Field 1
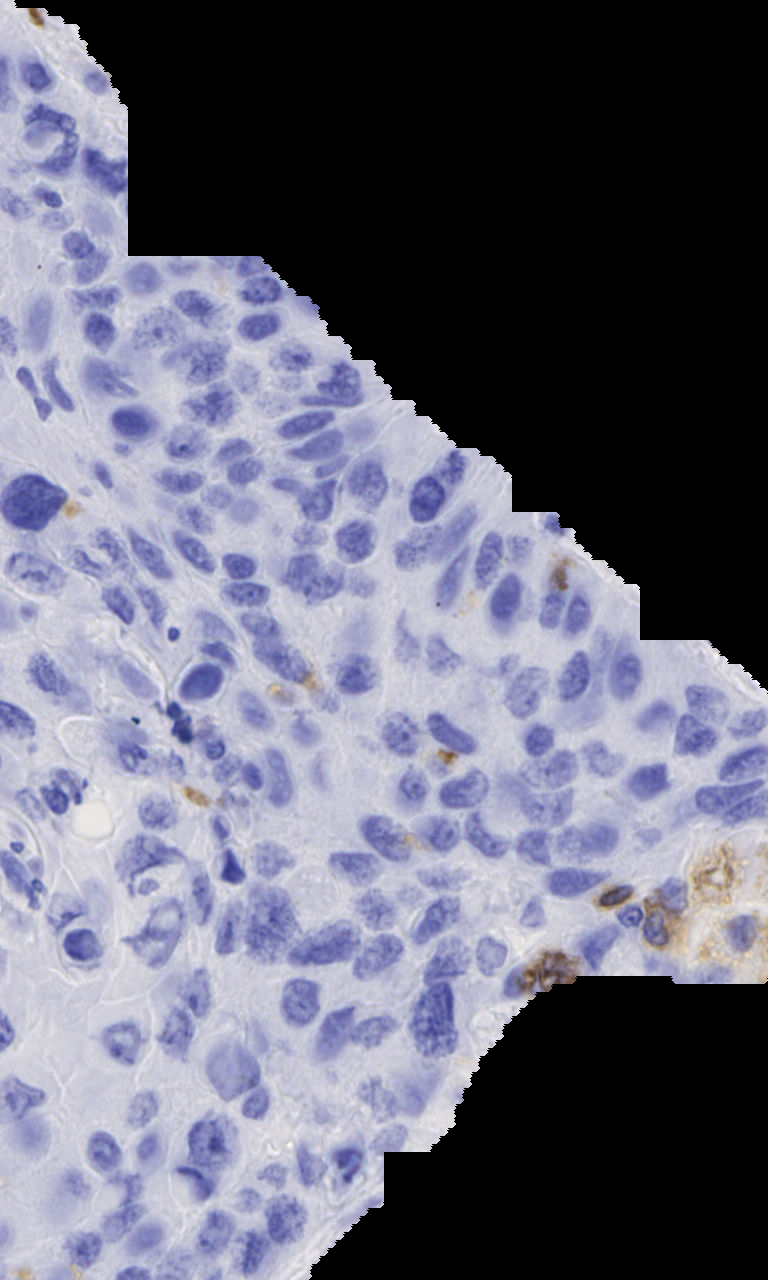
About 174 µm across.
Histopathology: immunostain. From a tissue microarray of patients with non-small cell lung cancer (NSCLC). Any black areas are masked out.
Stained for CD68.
Predominantly tumor tissue.
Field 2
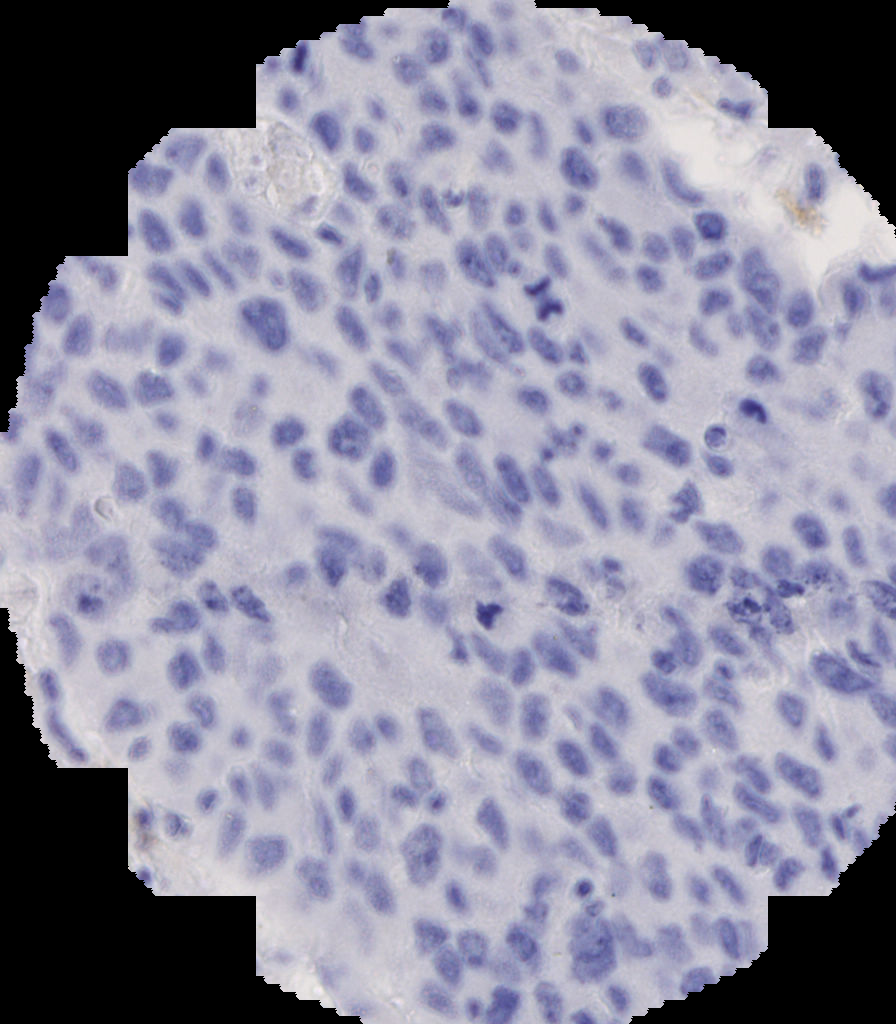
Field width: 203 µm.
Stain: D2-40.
This field shows tumor tissue.